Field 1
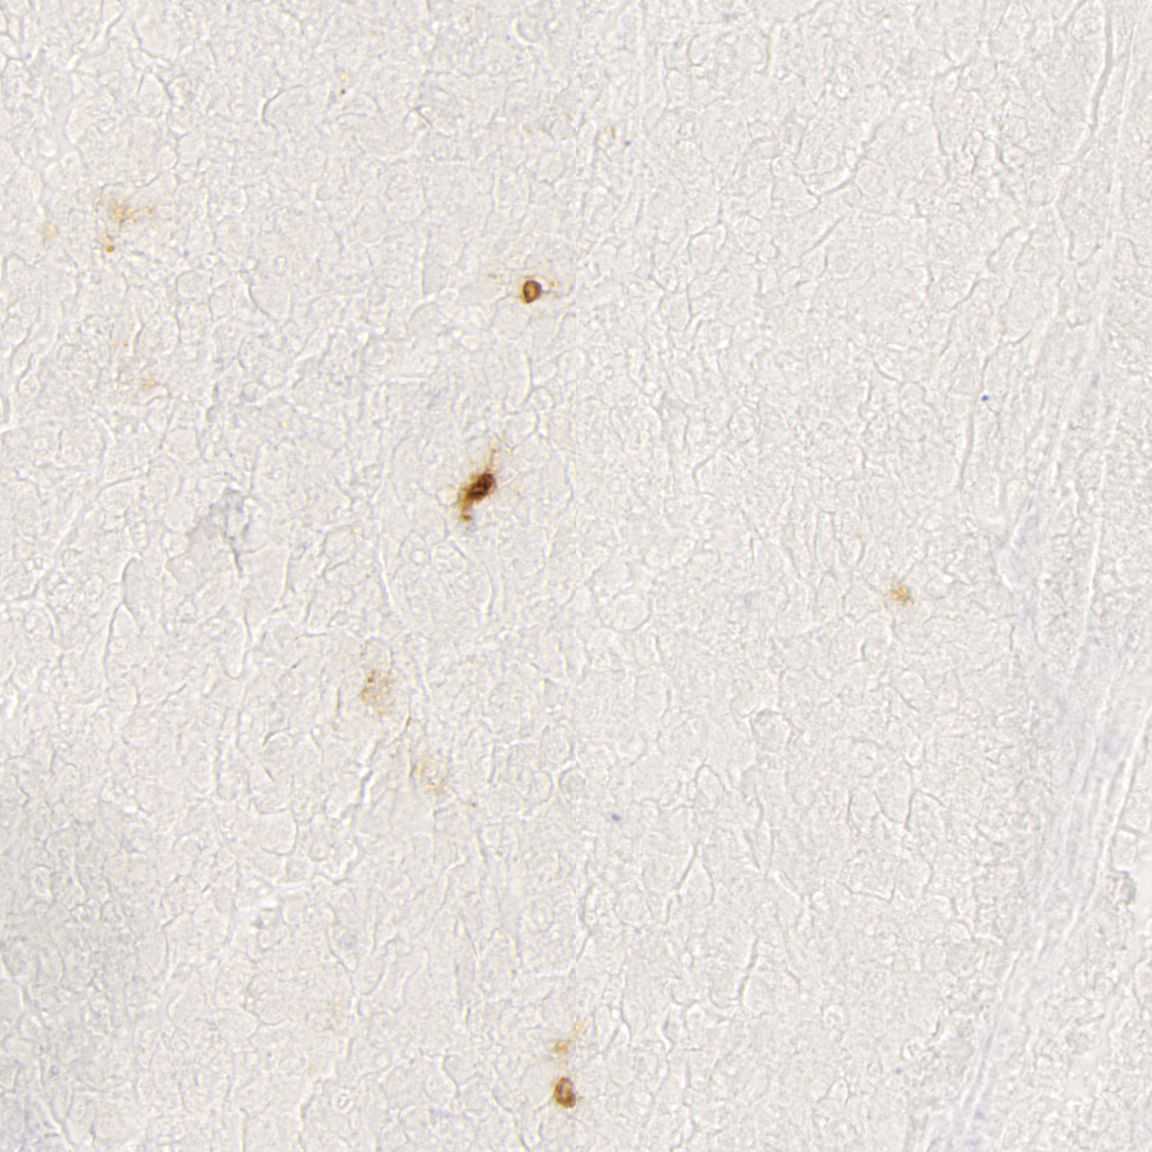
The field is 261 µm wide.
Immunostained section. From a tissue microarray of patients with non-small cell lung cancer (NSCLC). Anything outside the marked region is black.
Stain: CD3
Tissue: necrosis
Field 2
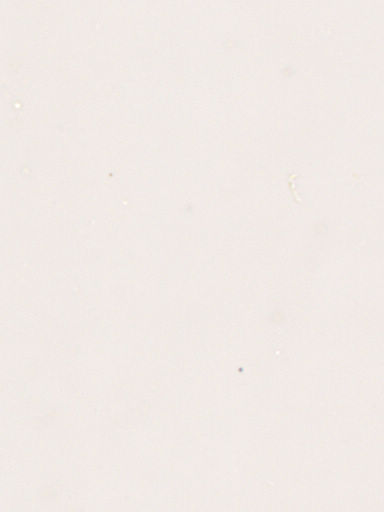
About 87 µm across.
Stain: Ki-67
Tissue: background